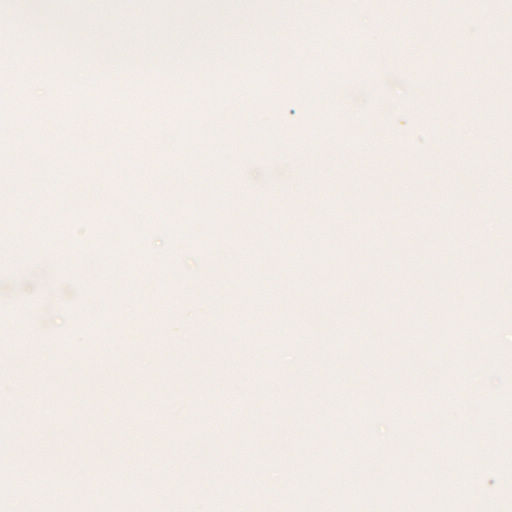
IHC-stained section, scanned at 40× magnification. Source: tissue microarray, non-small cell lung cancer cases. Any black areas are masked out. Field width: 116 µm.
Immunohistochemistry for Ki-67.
Tissue type: background.